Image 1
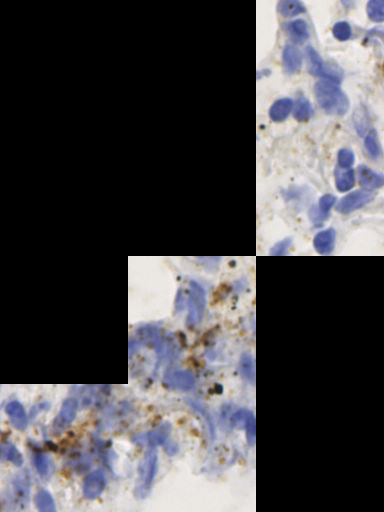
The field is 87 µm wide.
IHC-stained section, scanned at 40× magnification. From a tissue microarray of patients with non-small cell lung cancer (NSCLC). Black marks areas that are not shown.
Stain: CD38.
Tissue type: alveolar tissue.
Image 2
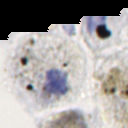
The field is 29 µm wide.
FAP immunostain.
This field shows alveolar tissue.
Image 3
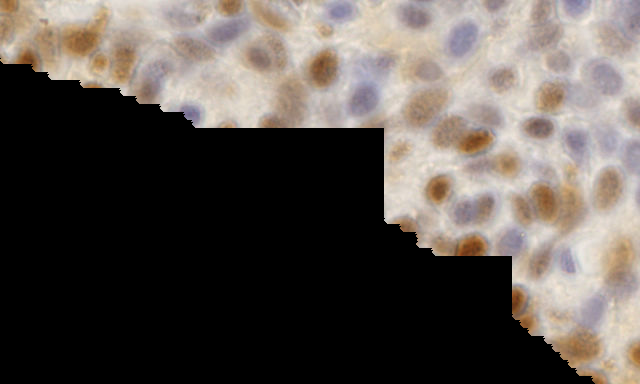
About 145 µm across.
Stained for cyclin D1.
Tumor cells.